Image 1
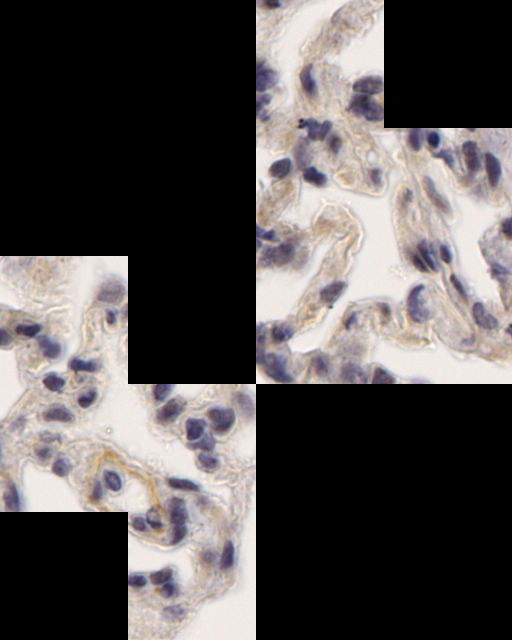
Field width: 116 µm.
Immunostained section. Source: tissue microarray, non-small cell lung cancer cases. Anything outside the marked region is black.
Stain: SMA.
Alveoli.
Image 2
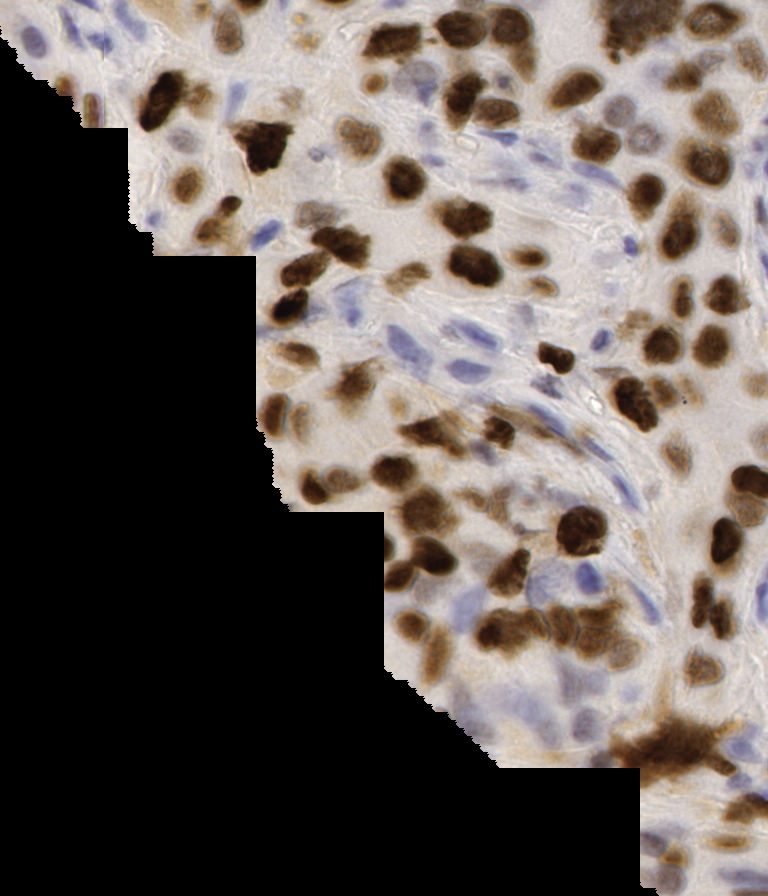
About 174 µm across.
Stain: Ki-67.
The region was marked as tumor tissue.
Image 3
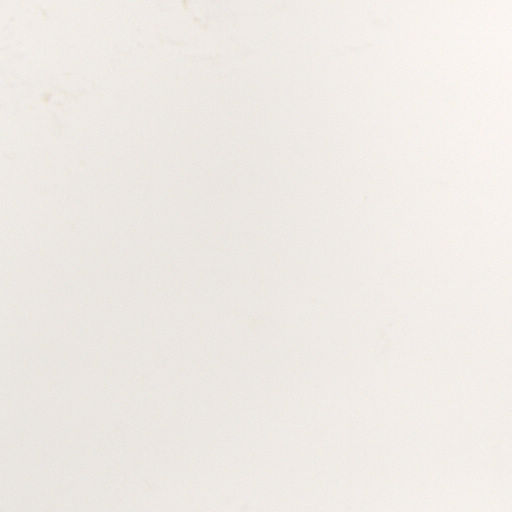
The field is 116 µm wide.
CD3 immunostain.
Background.
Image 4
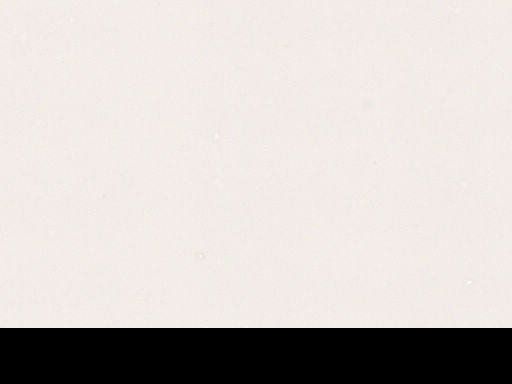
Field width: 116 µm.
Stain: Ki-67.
Labeled "background".